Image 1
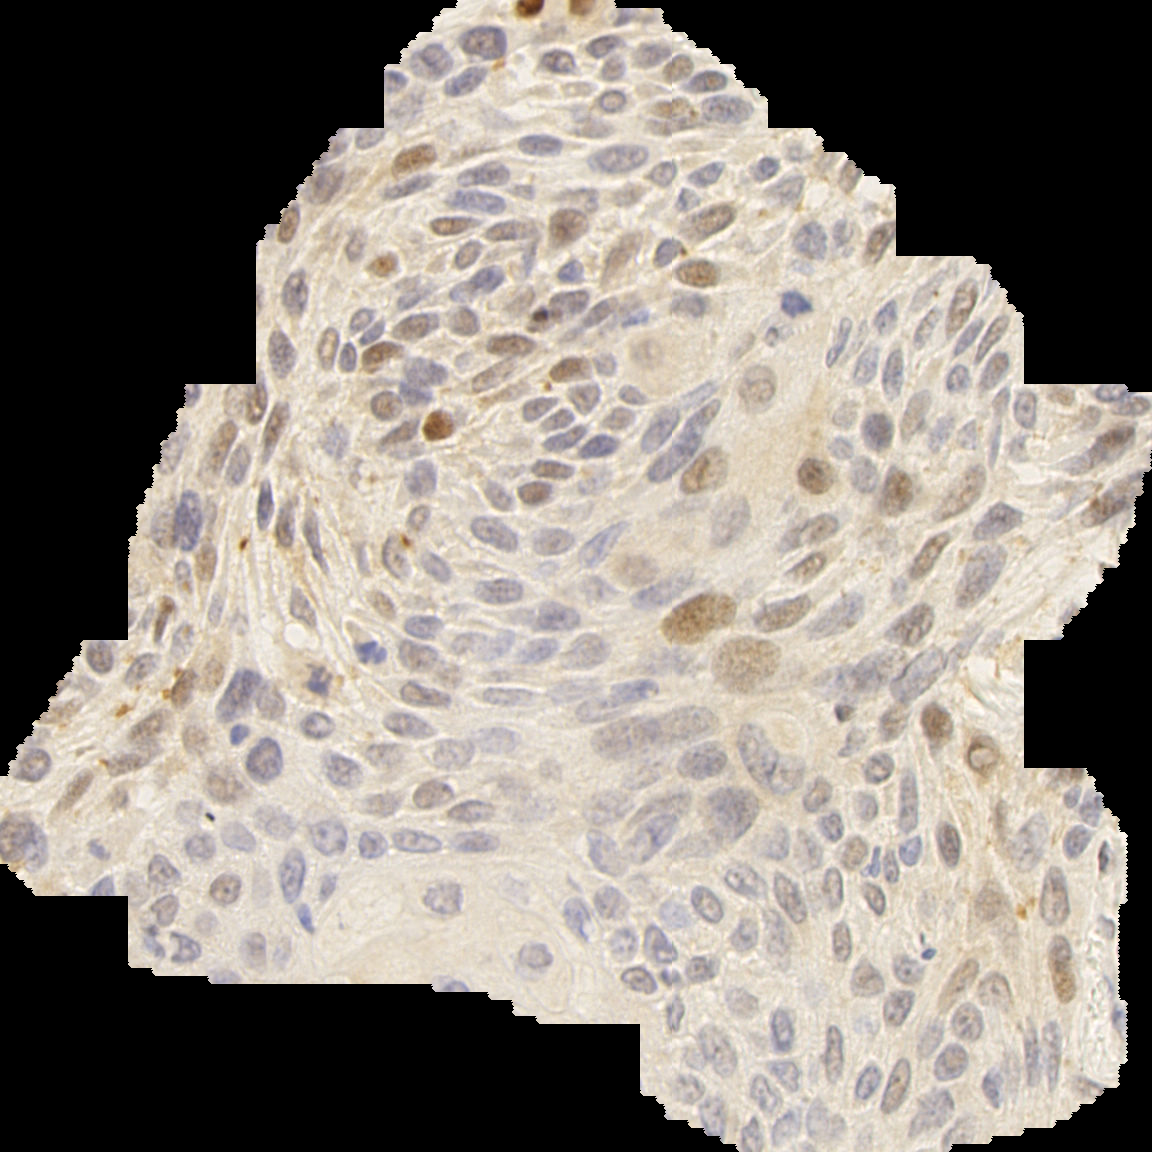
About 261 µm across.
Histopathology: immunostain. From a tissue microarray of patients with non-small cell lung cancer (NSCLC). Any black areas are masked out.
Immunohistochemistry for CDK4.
This field shows tumor.
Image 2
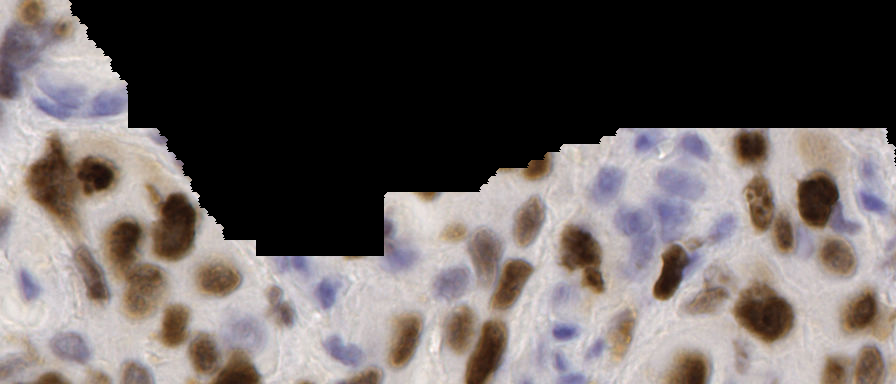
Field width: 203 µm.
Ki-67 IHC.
Predominantly tumor.
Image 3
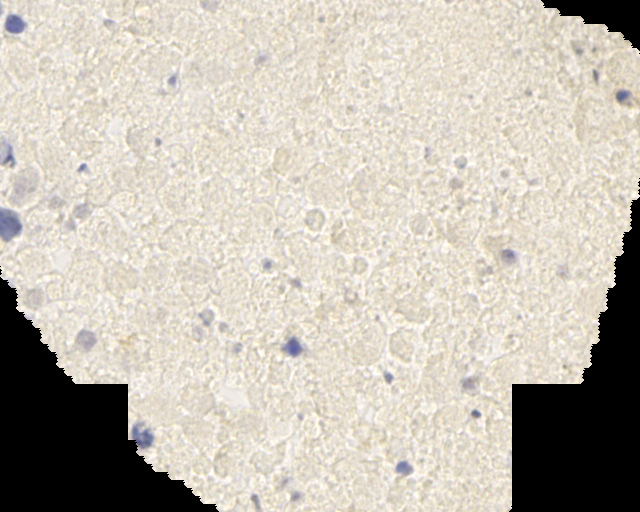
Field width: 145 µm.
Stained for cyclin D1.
Necrosis.
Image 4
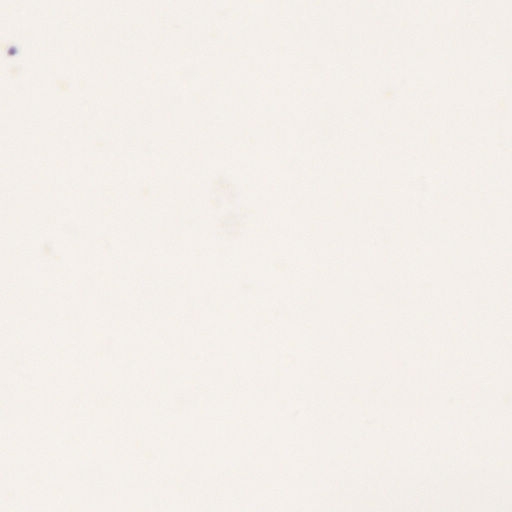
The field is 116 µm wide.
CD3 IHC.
Labeled "background".